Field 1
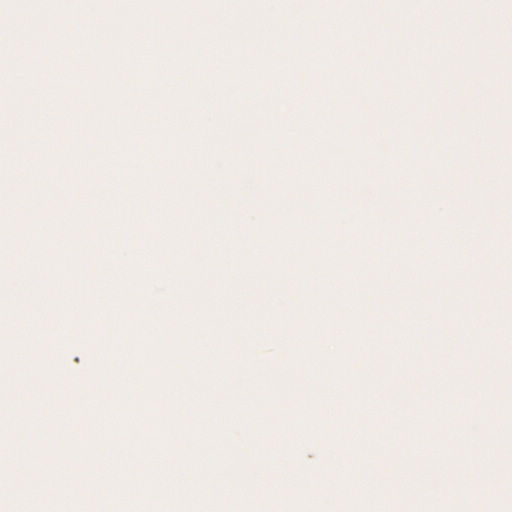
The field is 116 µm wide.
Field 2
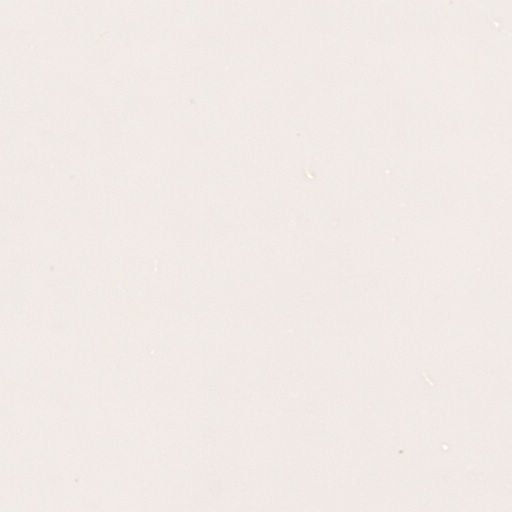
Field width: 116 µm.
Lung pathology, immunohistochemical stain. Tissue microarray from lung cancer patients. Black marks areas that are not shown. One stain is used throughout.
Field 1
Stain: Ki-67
Tissue: background
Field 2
Tissue: background